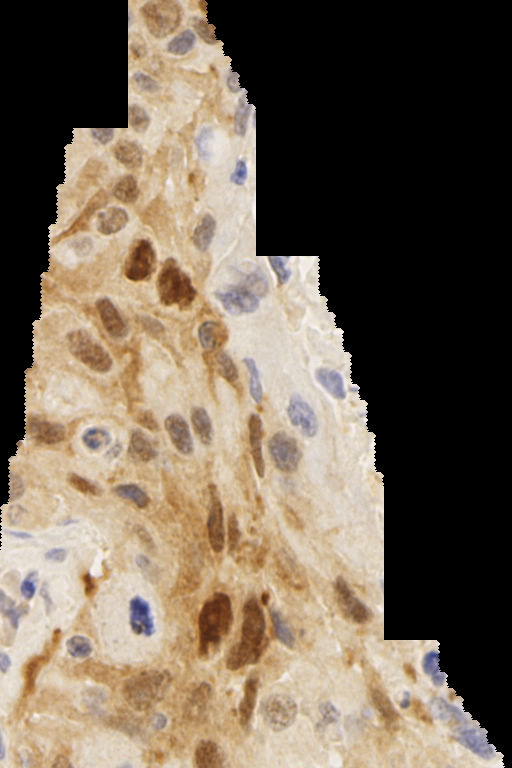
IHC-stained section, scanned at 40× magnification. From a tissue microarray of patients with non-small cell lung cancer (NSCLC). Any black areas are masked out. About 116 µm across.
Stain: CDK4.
{"tissue": "tumor"}